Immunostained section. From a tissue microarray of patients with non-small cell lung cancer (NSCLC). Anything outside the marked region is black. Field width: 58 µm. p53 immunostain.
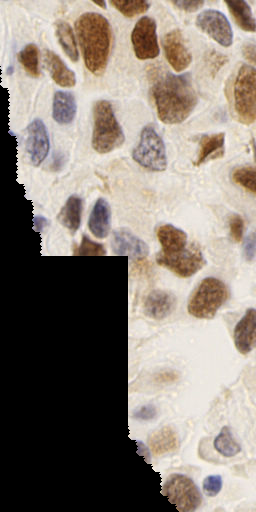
Tissue type: tumor cells.